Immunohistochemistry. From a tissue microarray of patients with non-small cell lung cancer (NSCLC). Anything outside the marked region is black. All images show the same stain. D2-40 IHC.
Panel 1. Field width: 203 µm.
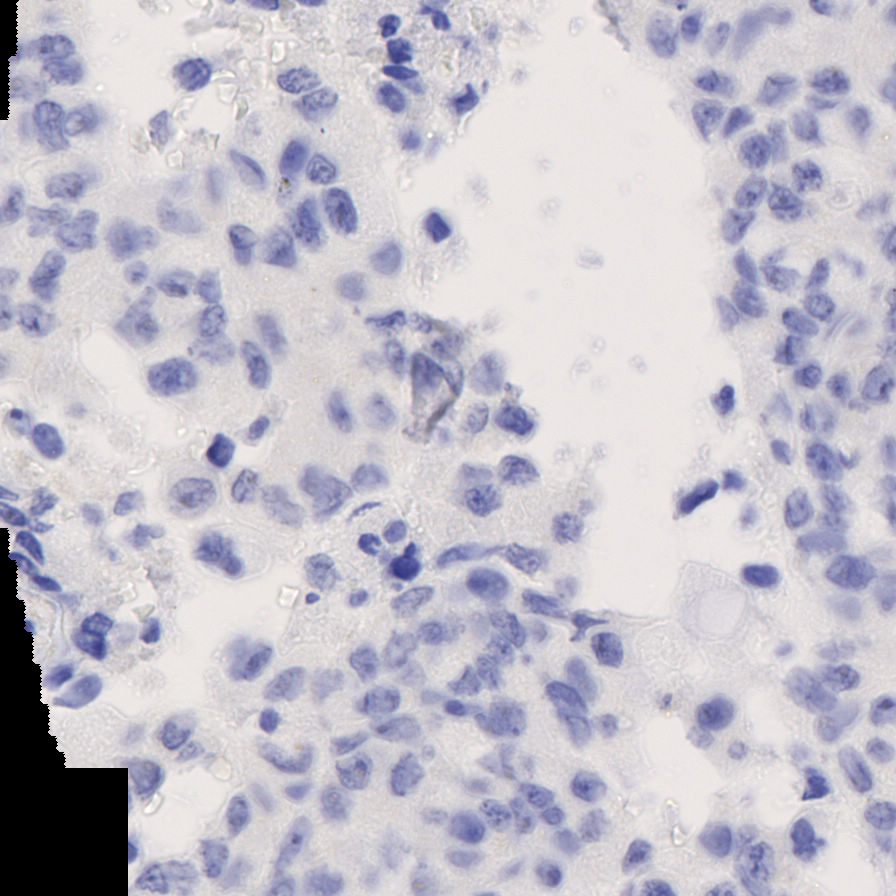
This field shows tumor tissue.
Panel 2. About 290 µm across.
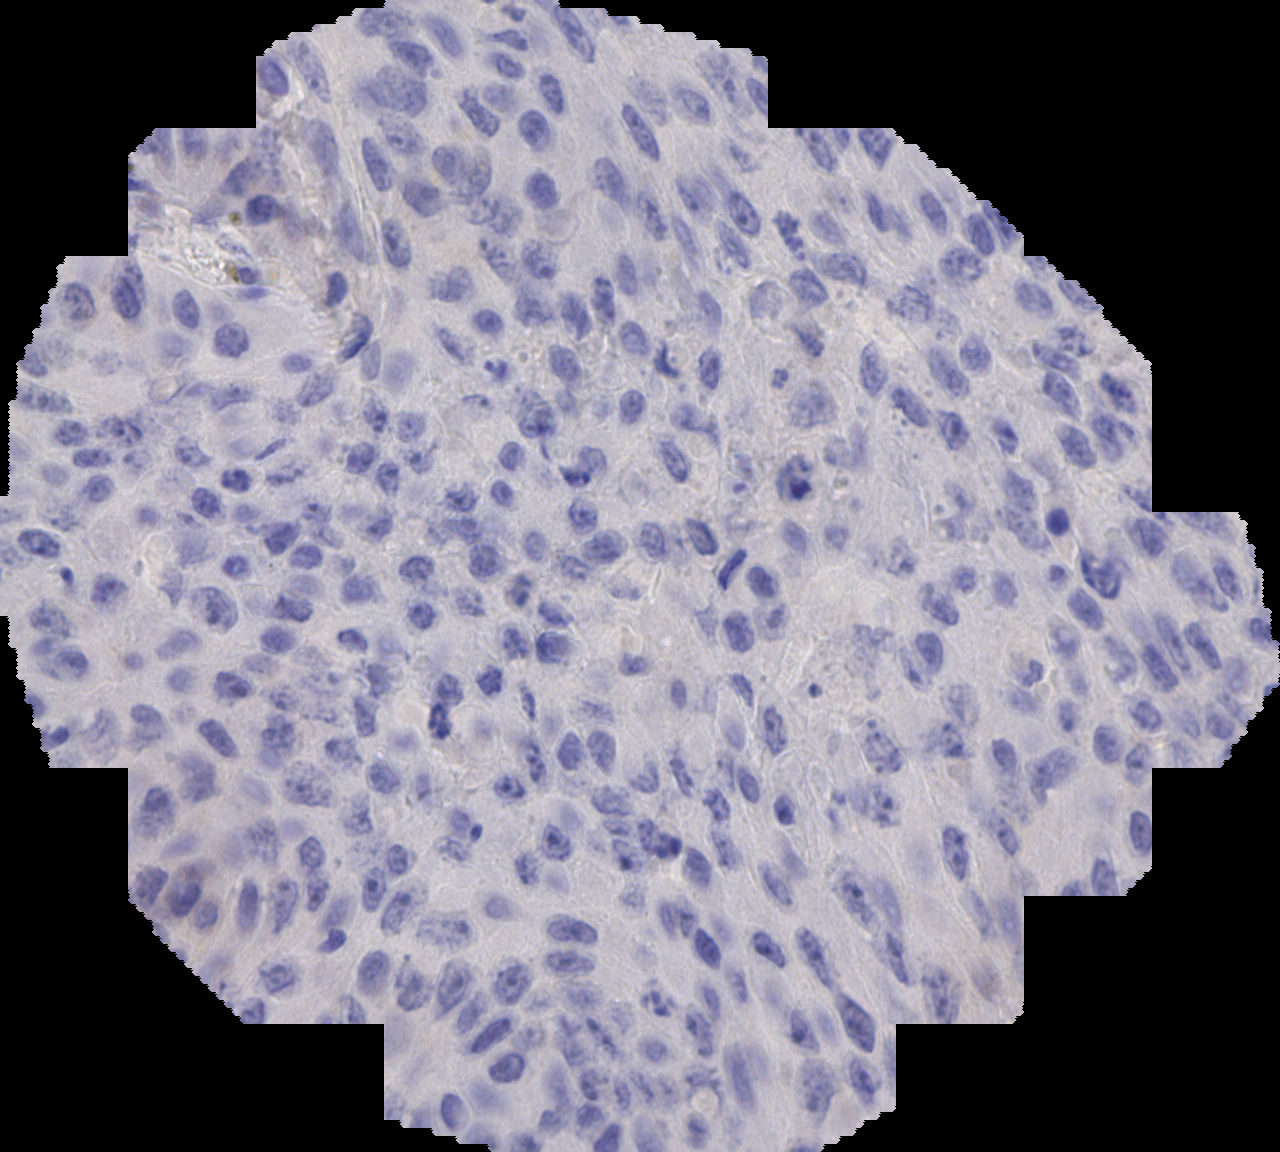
The region was marked as tumor tissue.
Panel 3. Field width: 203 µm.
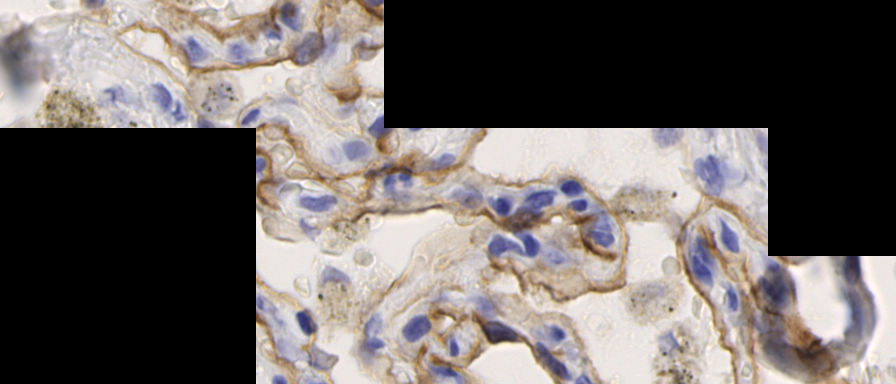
The region was marked as alveoli.